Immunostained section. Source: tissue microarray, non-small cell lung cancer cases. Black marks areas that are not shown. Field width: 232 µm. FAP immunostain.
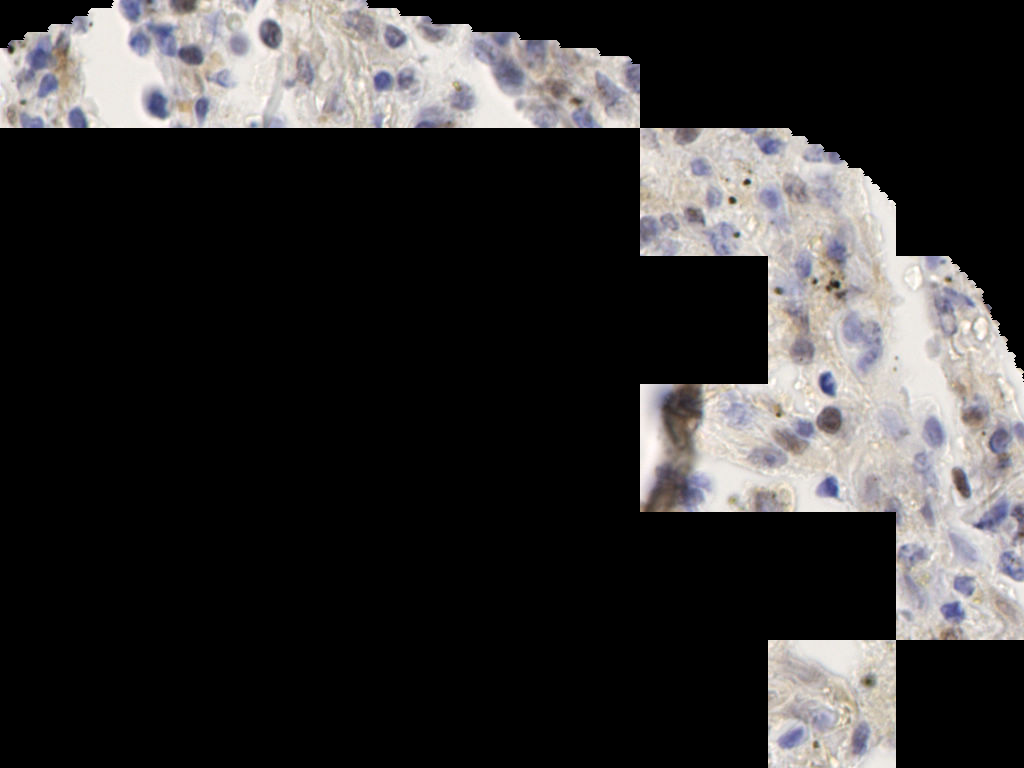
{"tissue": "alveoli"}